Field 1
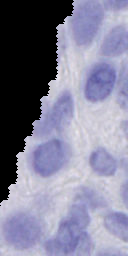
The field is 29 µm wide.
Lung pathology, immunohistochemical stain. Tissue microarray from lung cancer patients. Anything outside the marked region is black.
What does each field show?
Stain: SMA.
Tumor.
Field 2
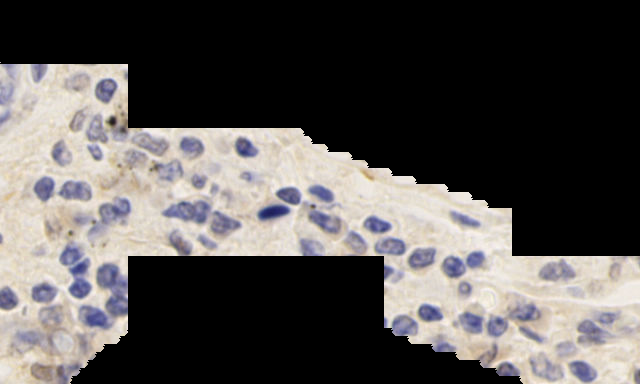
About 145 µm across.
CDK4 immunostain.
Stroma.
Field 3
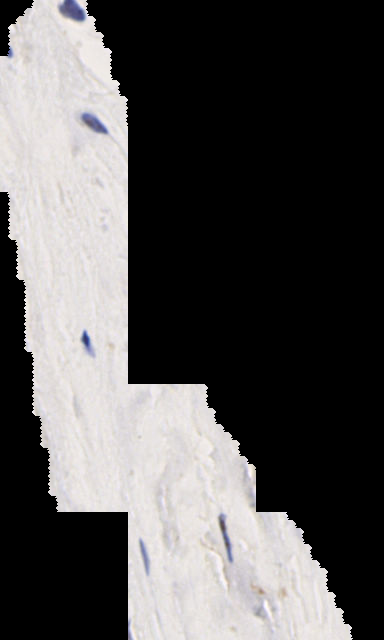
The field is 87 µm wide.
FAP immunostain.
Stroma.
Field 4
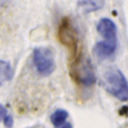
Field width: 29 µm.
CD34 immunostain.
Alveolar tissue.
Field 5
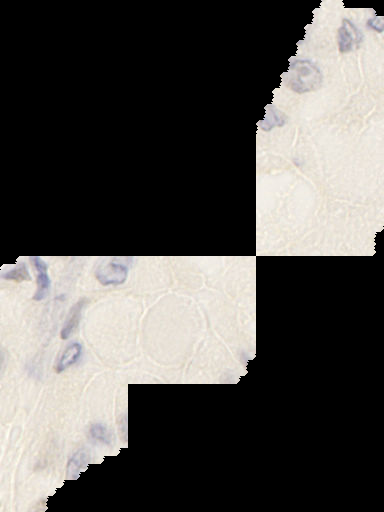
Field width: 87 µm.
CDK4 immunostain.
Tumor.